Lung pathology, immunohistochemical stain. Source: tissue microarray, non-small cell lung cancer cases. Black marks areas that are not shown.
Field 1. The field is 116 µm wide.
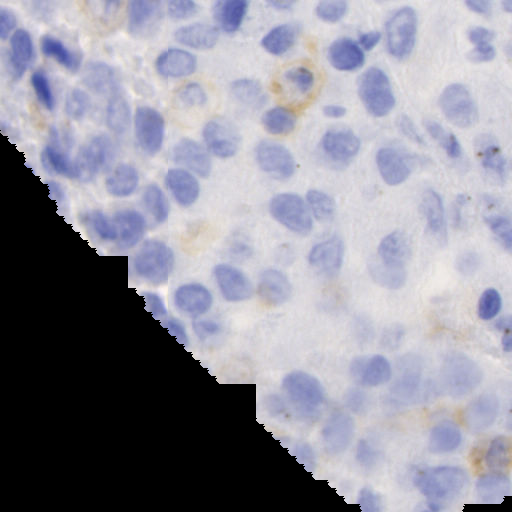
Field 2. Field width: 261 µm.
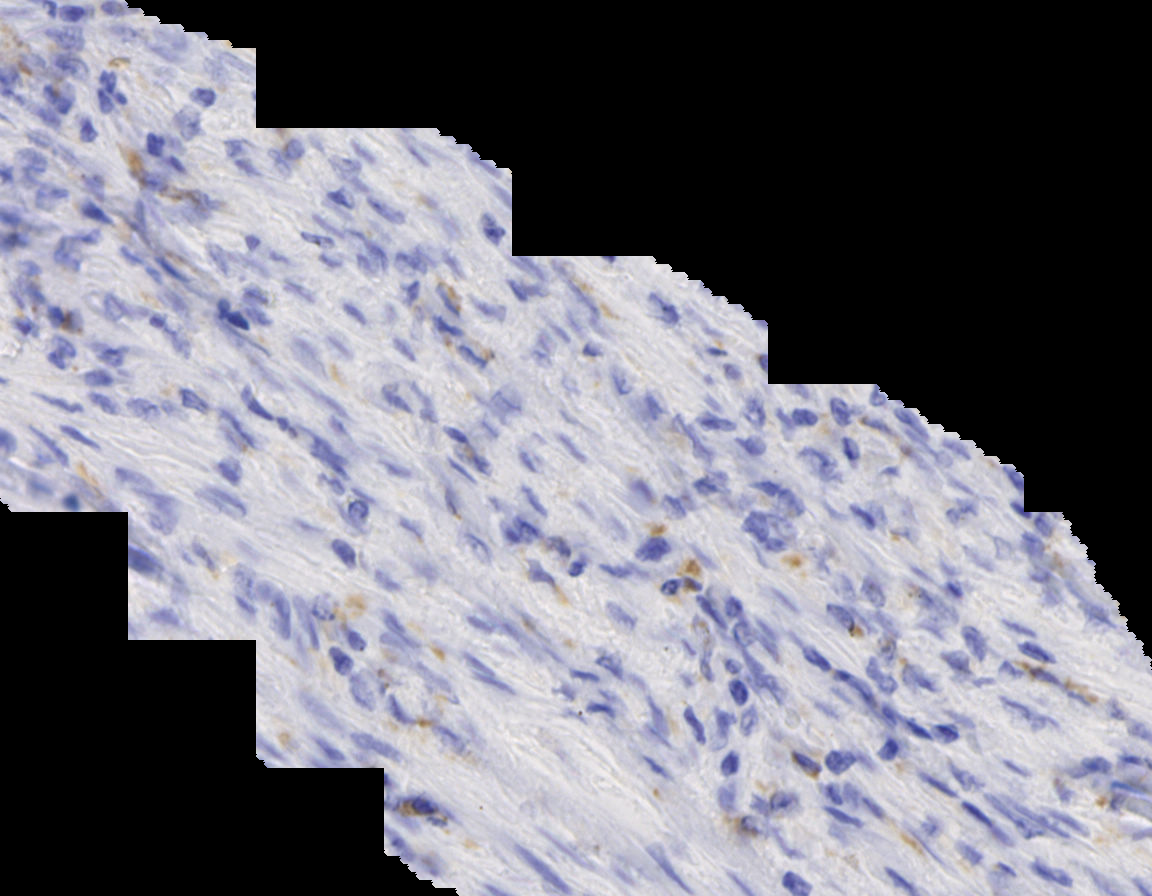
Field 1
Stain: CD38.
The field consists mainly of tumor cells.
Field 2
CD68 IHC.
The region was marked as stromal tissue.